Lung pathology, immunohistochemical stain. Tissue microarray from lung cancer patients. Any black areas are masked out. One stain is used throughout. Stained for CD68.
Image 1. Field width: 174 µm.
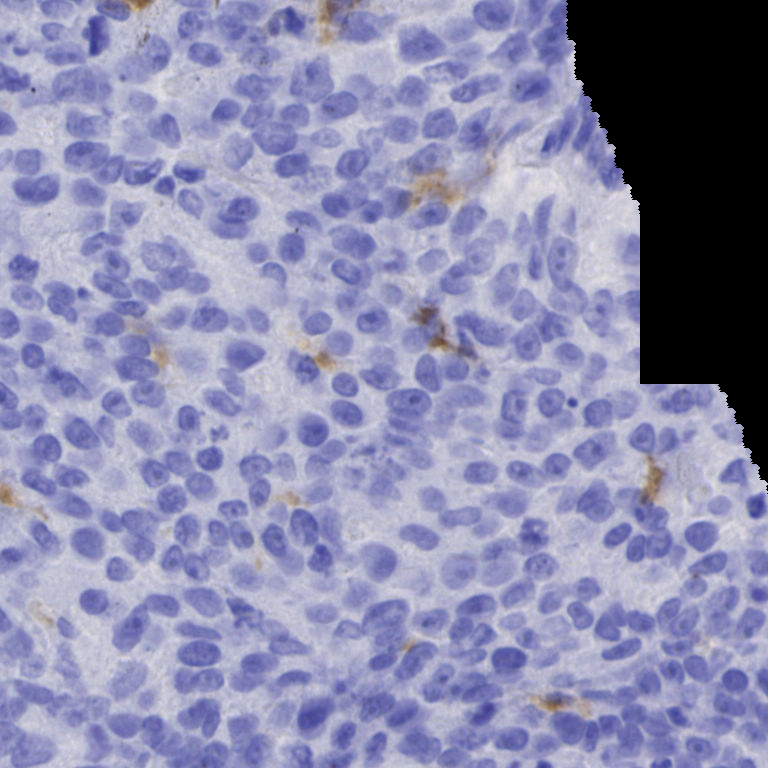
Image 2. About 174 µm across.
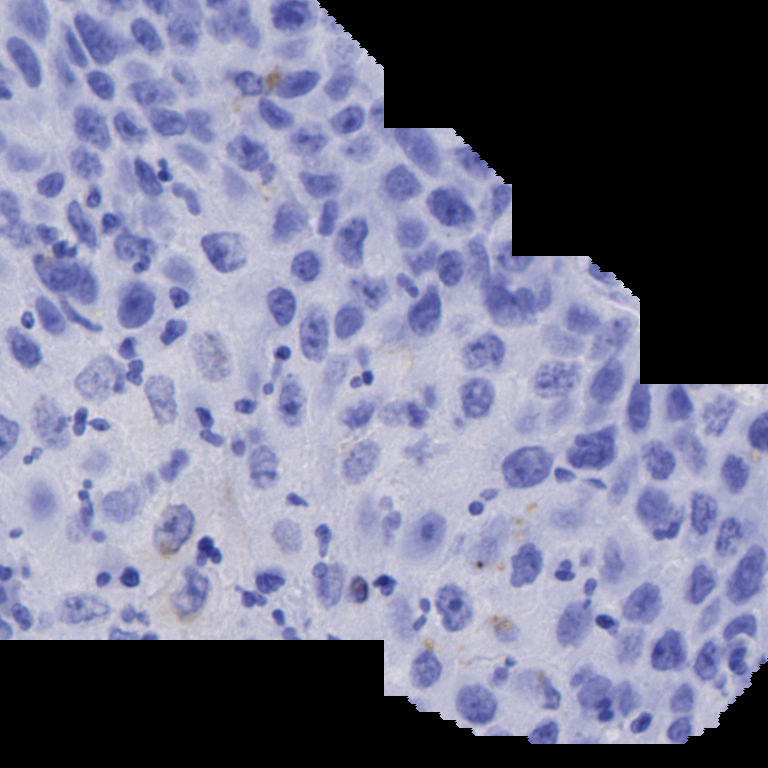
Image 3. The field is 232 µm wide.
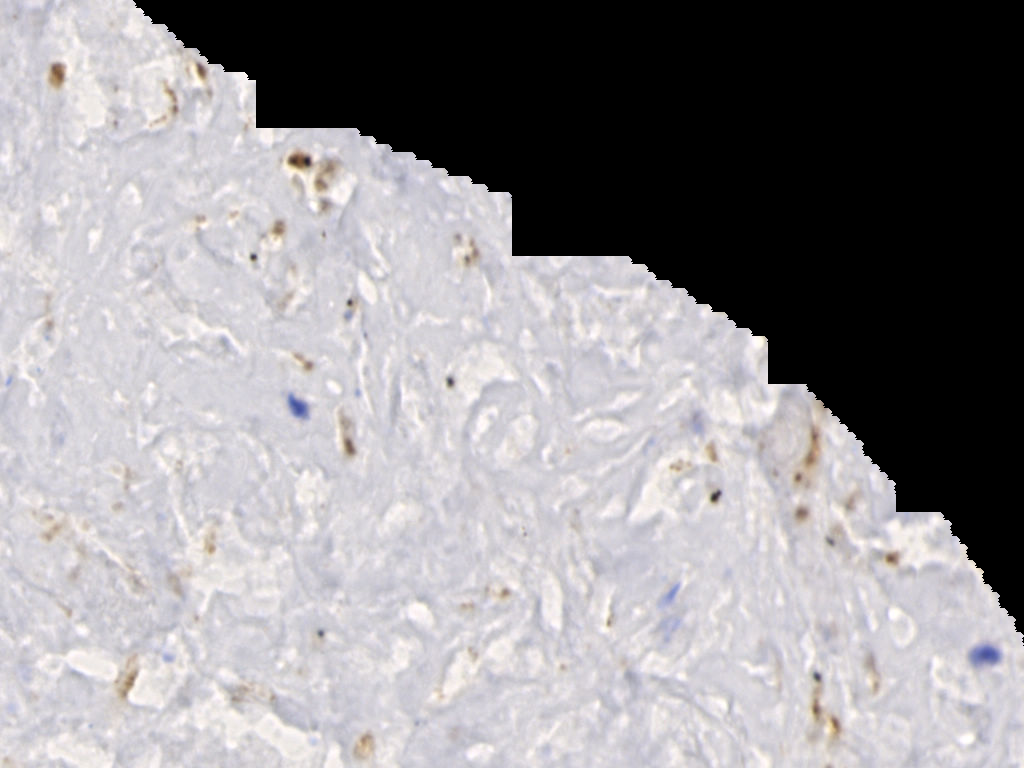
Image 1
The field consists mainly of tumor tissue.
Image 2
Tissue type: tumor tissue.
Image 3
Tissue type: necrotic tissue.